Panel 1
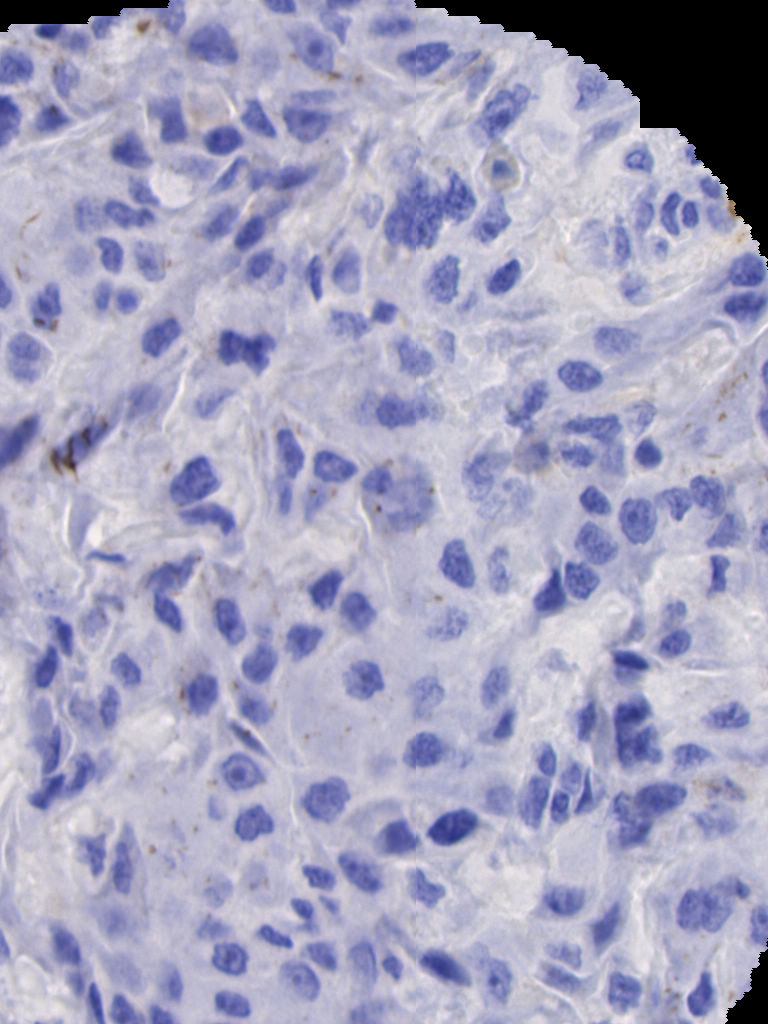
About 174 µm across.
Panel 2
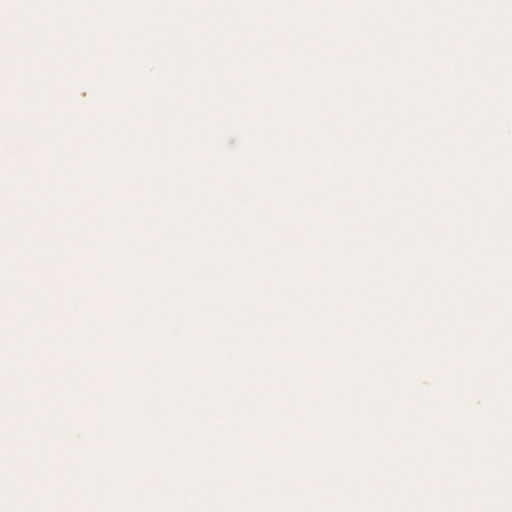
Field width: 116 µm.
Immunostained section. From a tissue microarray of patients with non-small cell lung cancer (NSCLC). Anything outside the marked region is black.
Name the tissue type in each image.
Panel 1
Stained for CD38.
Tumor cells.
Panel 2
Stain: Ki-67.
Background.